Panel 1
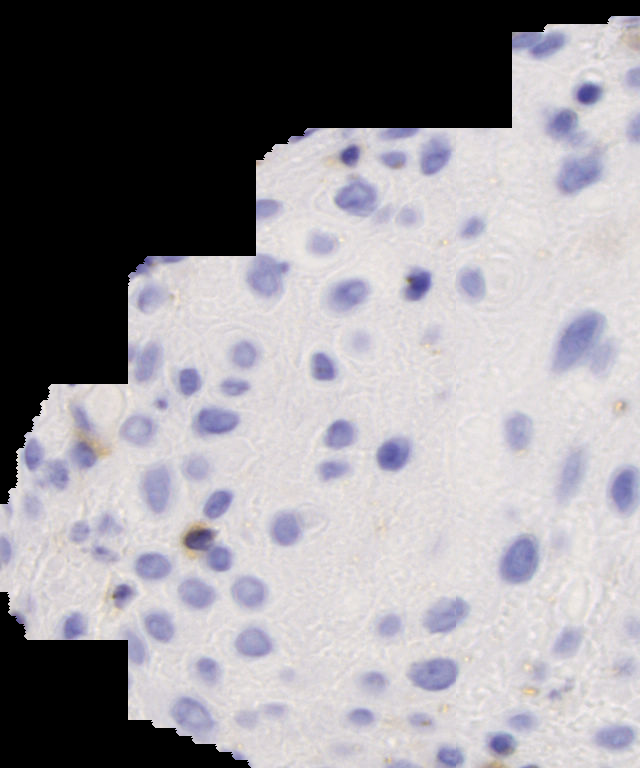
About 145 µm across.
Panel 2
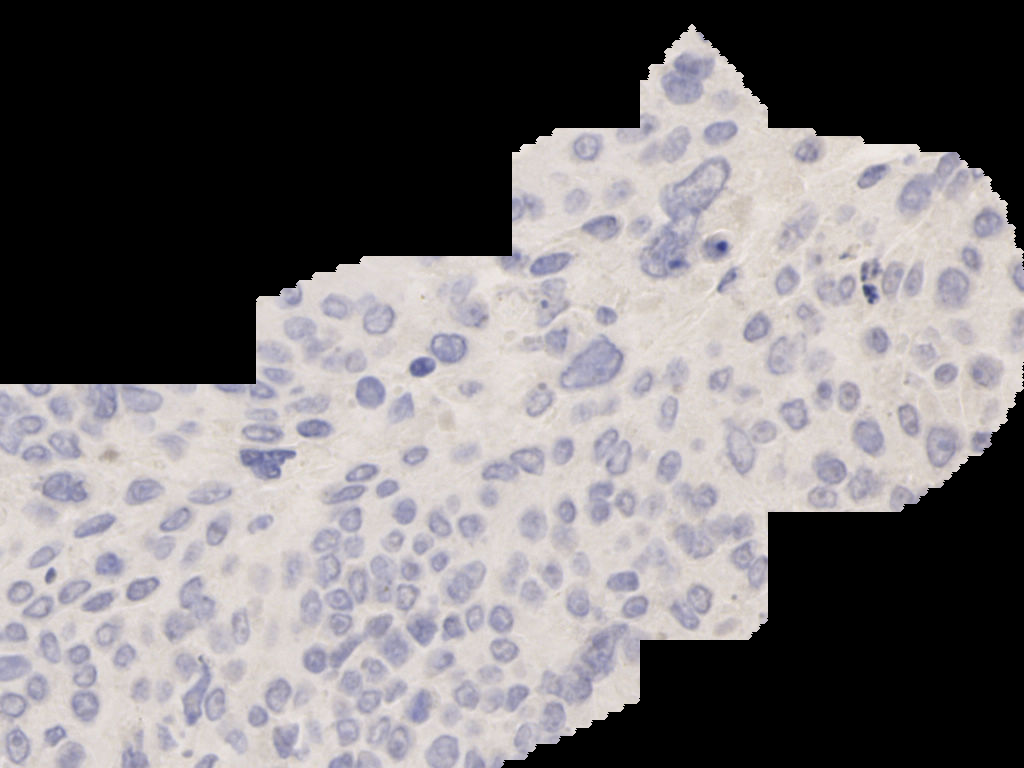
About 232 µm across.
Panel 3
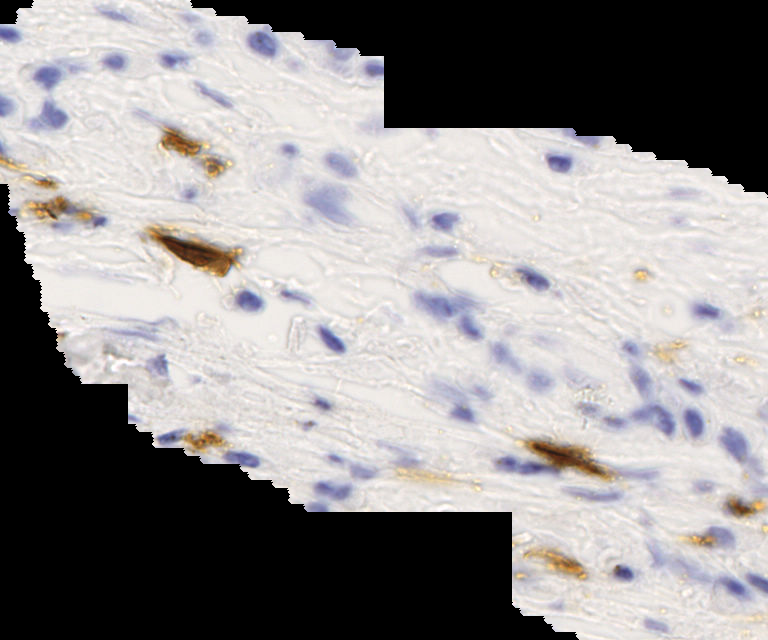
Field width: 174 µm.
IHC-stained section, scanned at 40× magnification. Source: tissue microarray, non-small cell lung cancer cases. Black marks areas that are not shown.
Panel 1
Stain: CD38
Tissue: tumor
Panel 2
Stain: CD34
Tissue: tumor
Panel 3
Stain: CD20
Tissue: stroma